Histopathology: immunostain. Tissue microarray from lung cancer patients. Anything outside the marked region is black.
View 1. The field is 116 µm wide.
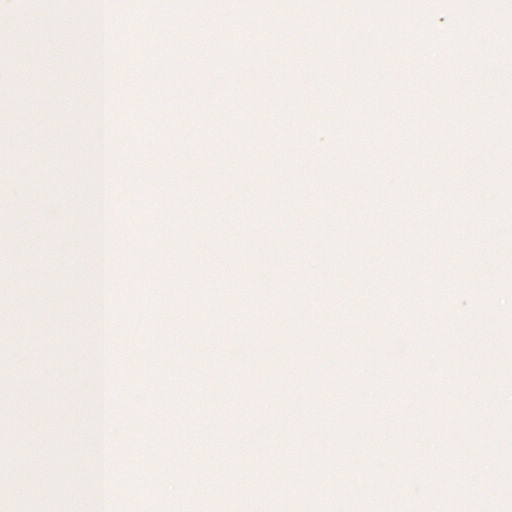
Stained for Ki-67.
Background.
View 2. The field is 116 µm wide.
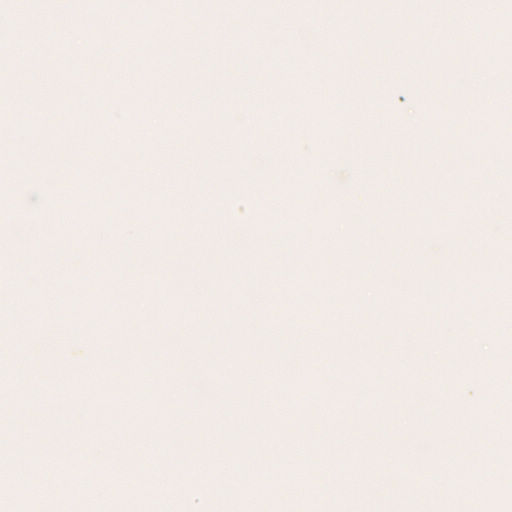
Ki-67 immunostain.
Background.
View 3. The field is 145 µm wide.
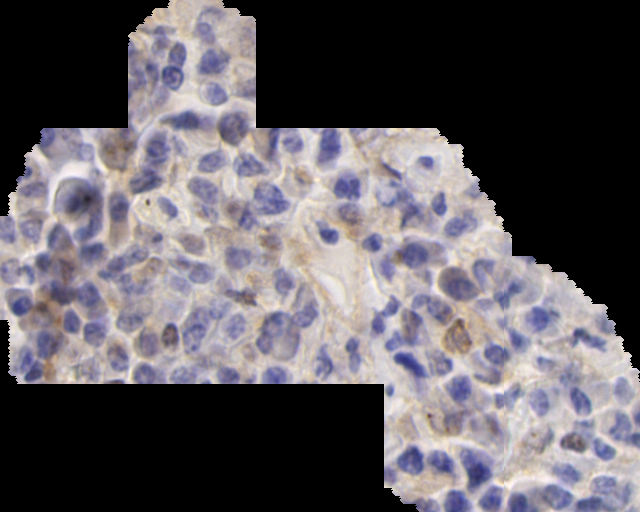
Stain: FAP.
This field shows immune cells.
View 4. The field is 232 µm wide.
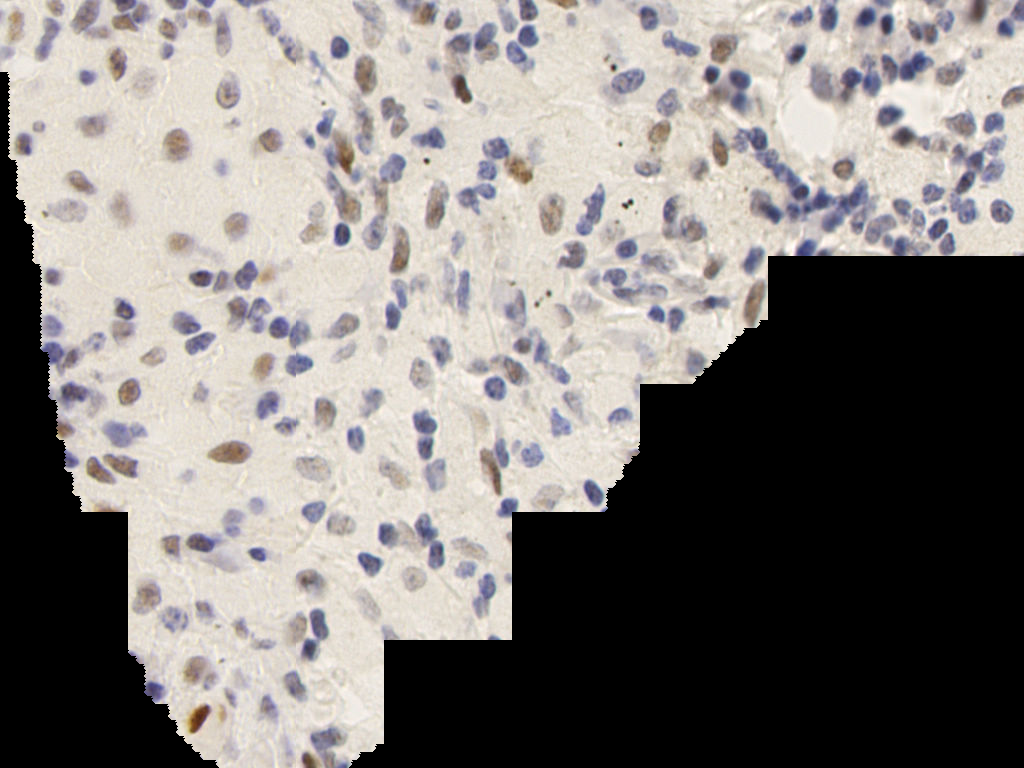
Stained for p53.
Stroma.